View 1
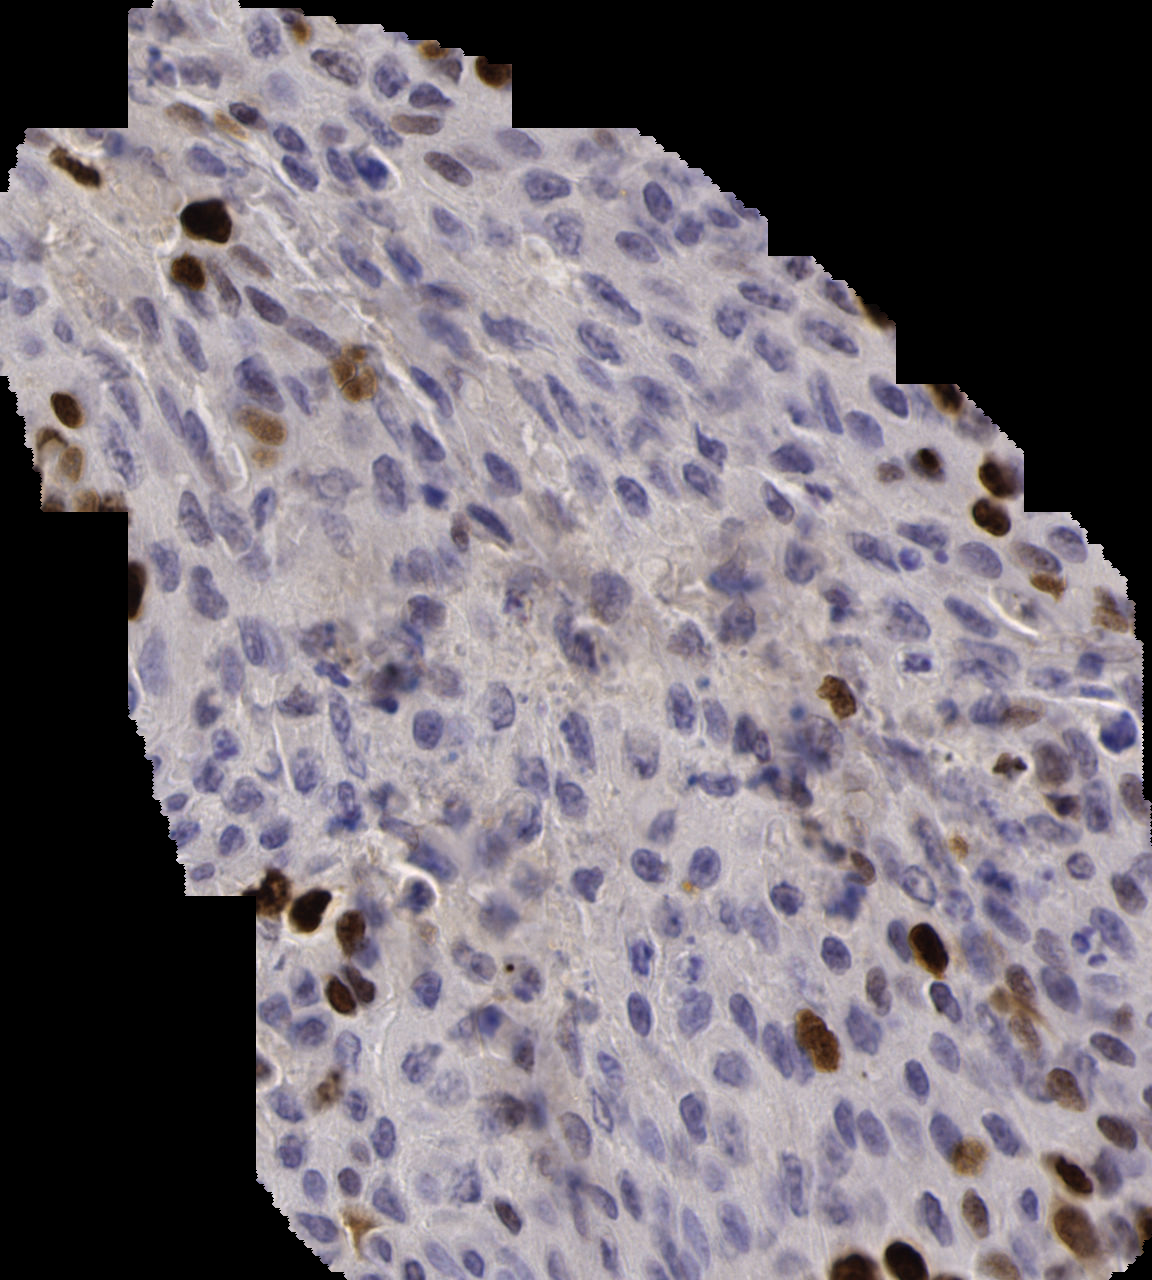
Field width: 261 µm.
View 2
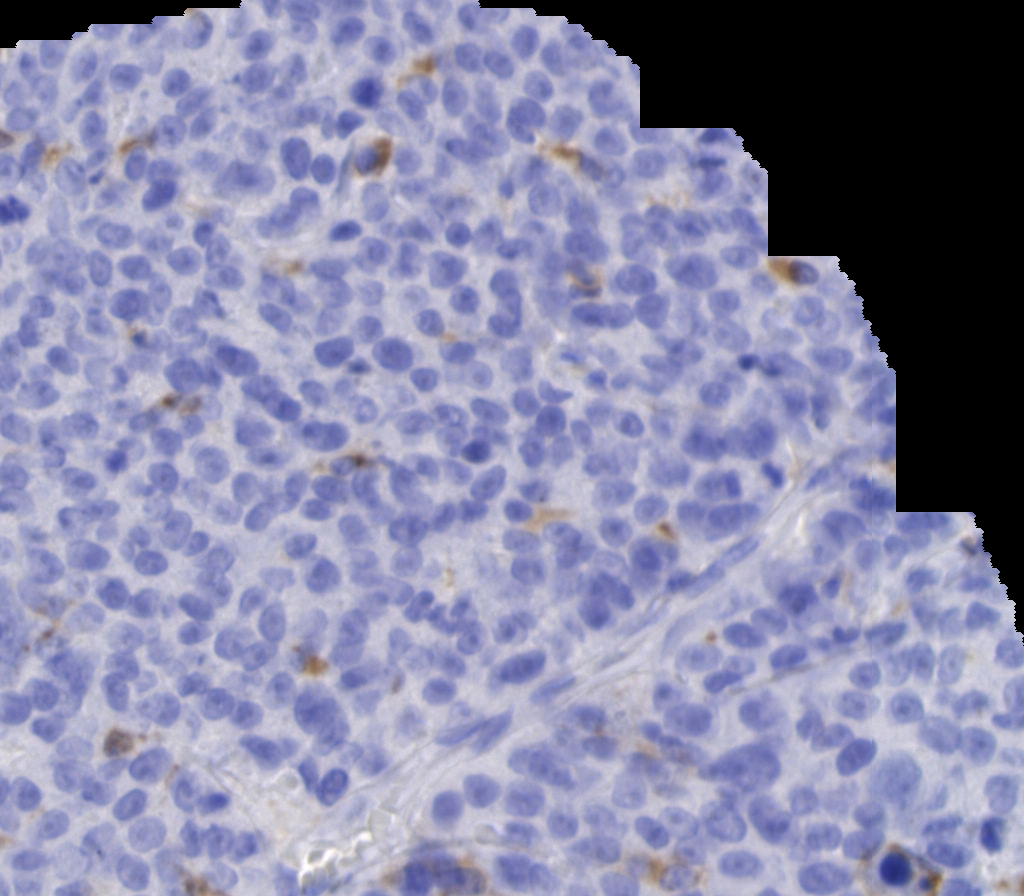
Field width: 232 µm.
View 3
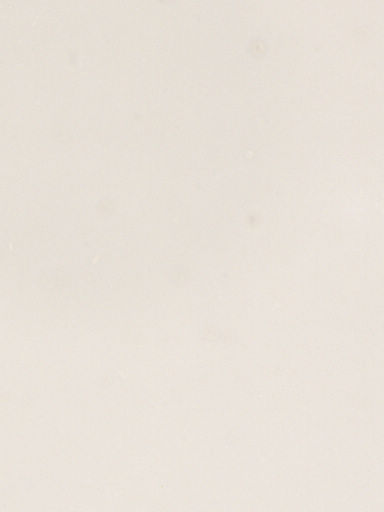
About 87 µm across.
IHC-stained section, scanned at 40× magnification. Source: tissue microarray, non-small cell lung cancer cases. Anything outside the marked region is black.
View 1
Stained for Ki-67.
The region was marked as tumor.
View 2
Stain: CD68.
This field shows tumor.
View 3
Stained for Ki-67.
Background.